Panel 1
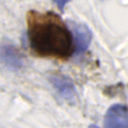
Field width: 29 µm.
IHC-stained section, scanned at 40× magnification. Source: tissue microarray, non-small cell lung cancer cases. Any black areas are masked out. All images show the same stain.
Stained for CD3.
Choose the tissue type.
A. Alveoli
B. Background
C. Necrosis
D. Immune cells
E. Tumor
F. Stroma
A. Alveoli
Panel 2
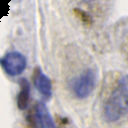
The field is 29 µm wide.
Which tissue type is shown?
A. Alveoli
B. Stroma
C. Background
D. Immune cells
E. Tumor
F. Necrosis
A. Alveoli